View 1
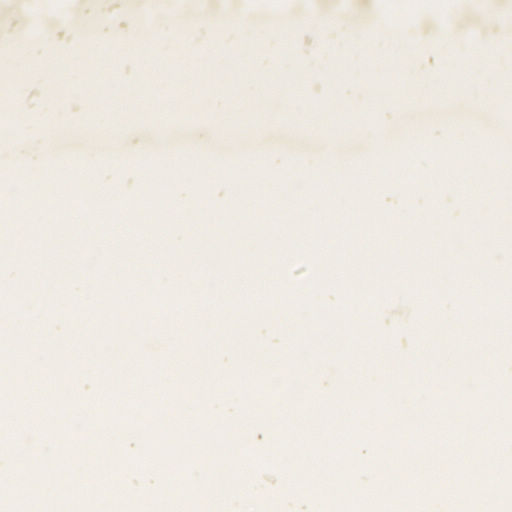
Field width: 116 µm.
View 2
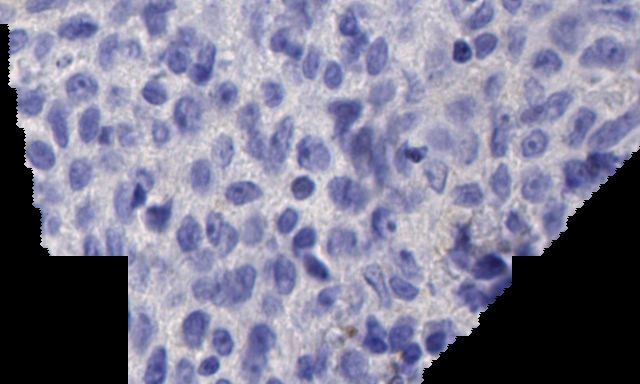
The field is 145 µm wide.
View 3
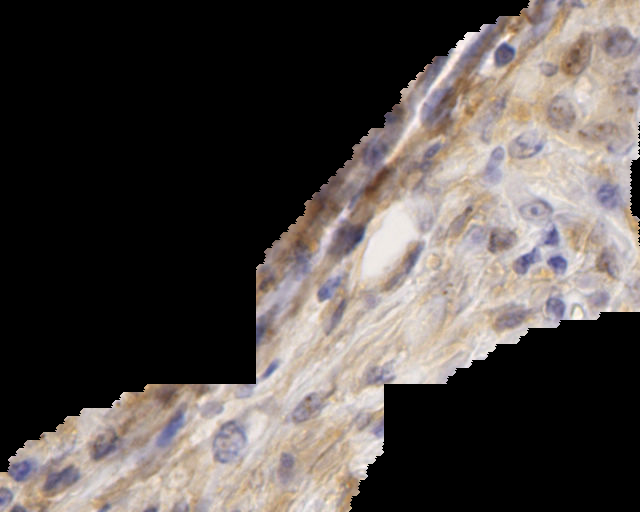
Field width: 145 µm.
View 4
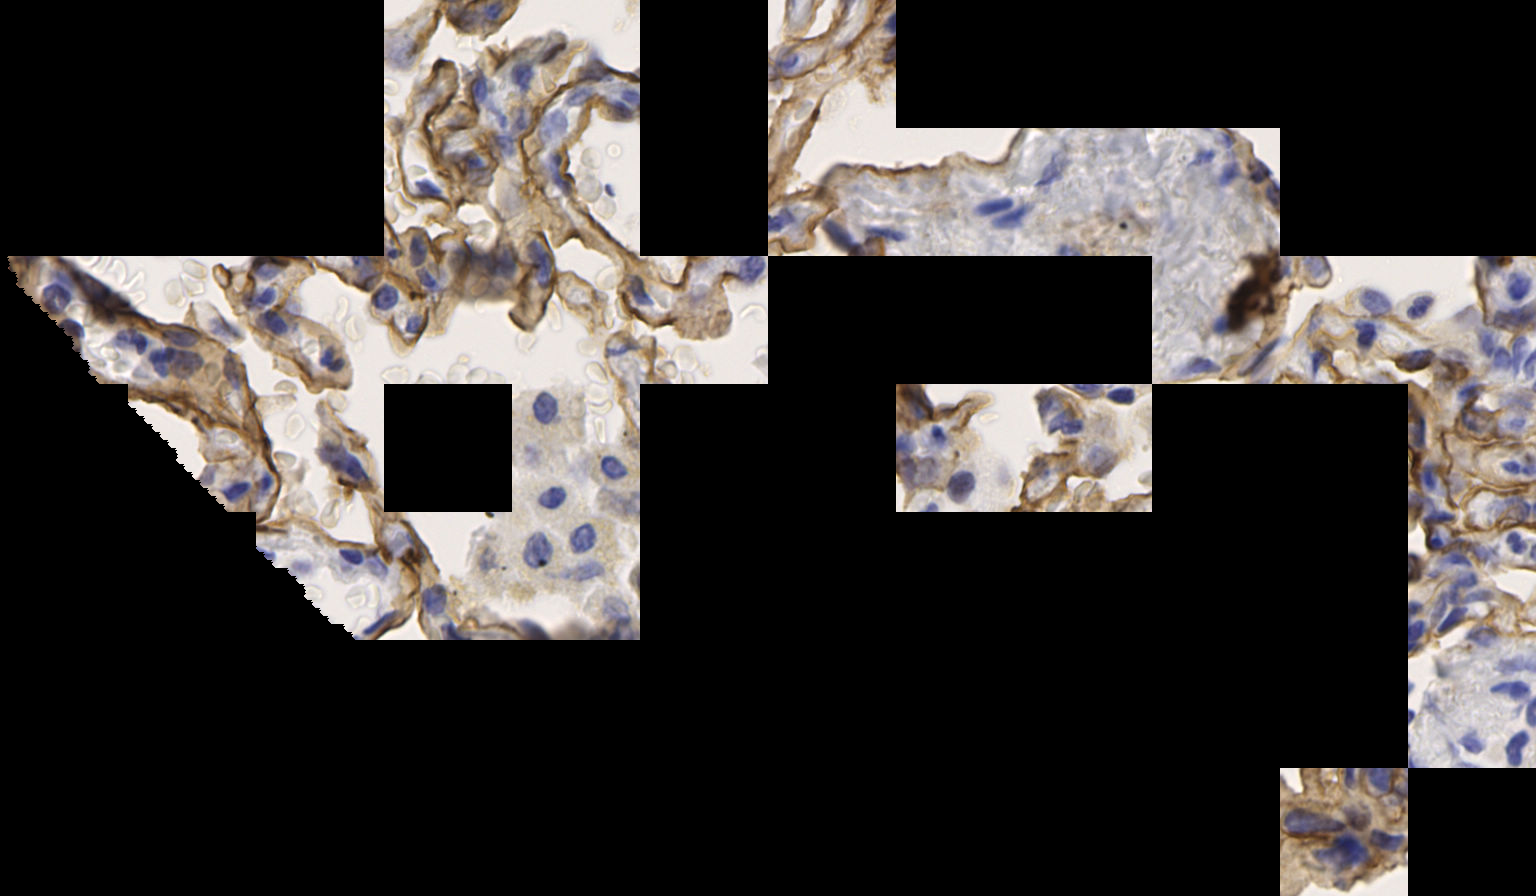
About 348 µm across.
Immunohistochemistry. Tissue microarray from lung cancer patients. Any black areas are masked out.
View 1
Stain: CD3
Tissue: background
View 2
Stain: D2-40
Tissue: tumor
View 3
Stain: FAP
Tissue: stroma
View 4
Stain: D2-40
Tissue: alveoli